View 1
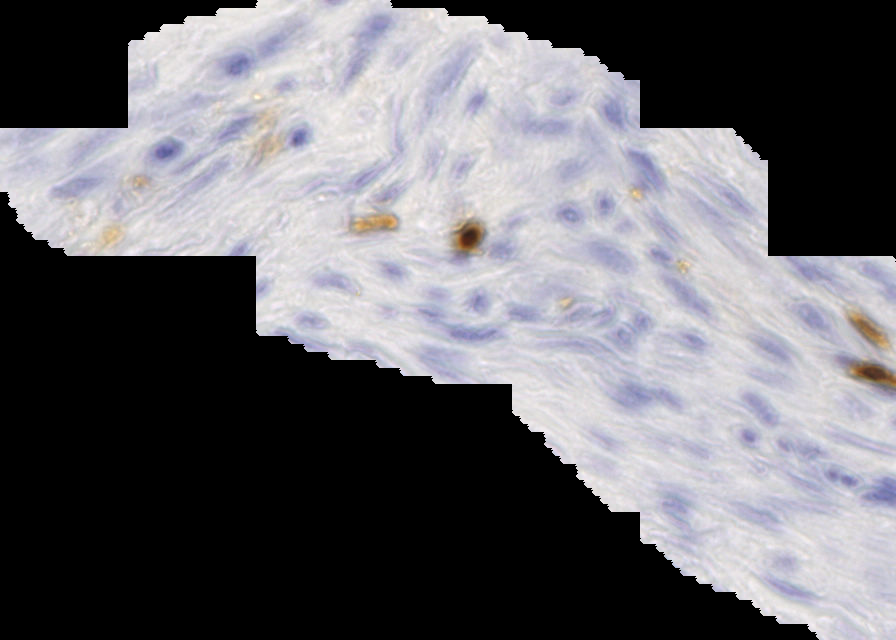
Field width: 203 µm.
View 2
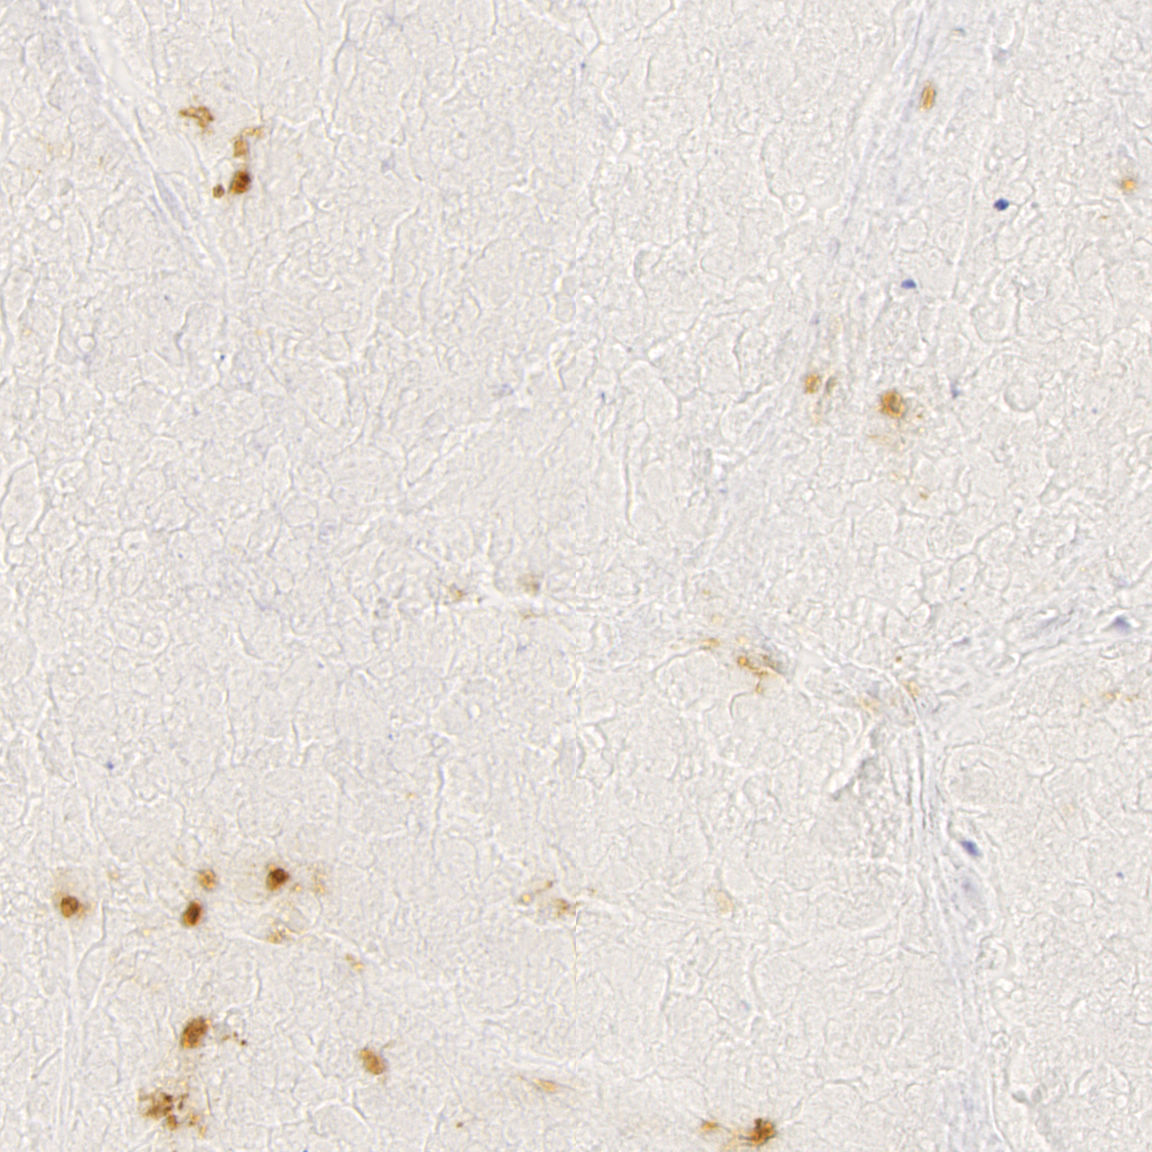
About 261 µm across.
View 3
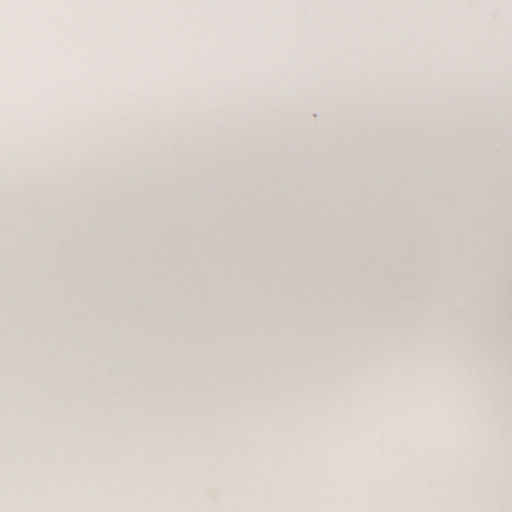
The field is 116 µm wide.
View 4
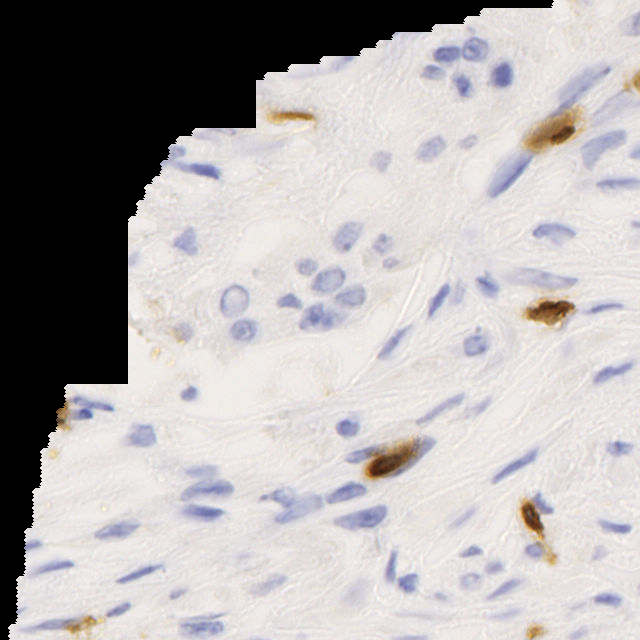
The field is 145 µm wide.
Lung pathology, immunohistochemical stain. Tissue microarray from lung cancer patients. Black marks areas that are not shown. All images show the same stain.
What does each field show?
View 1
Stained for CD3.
Stromal tissue.
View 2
Necrotic tissue.
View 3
Background.
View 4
Stromal tissue.